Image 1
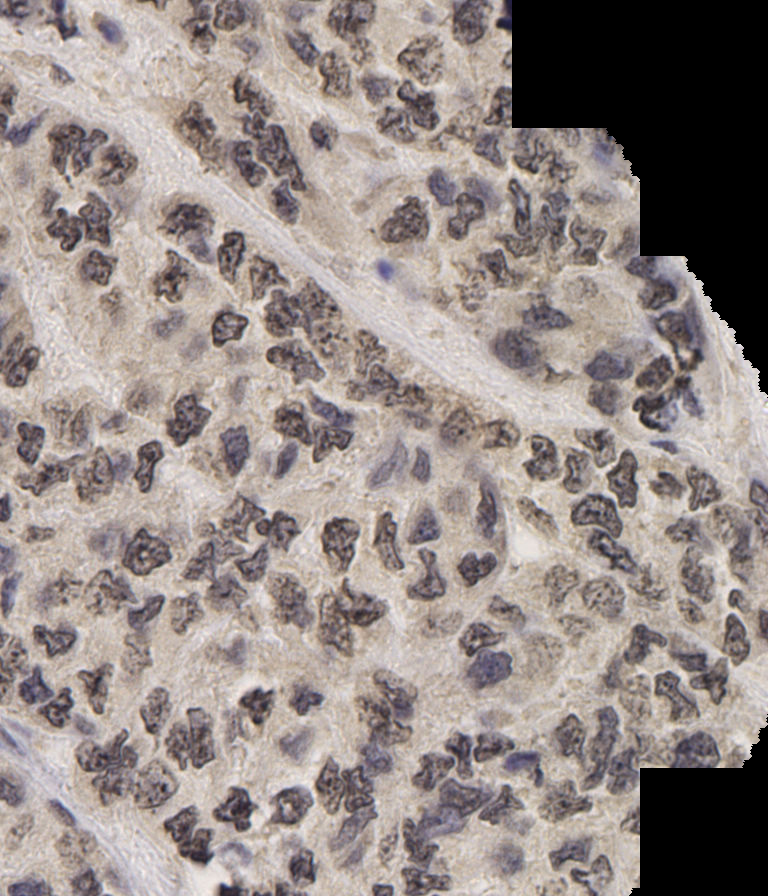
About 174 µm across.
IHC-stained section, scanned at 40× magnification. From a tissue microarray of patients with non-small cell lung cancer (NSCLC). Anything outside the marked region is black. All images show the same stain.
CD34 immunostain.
The field consists mainly of tumor cells.
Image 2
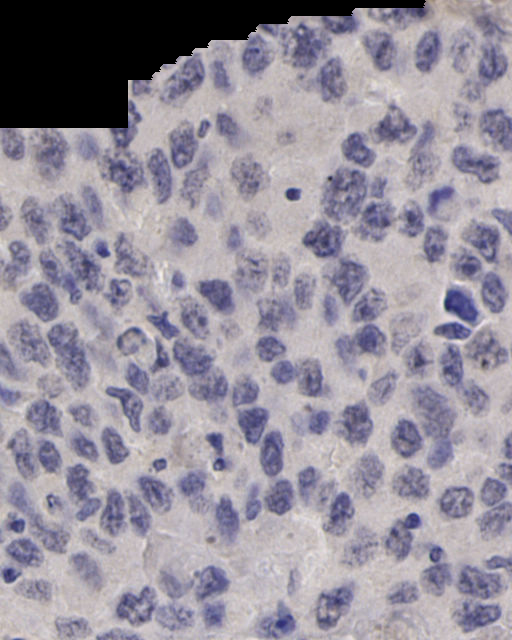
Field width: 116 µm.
The field consists mainly of tumor cells.